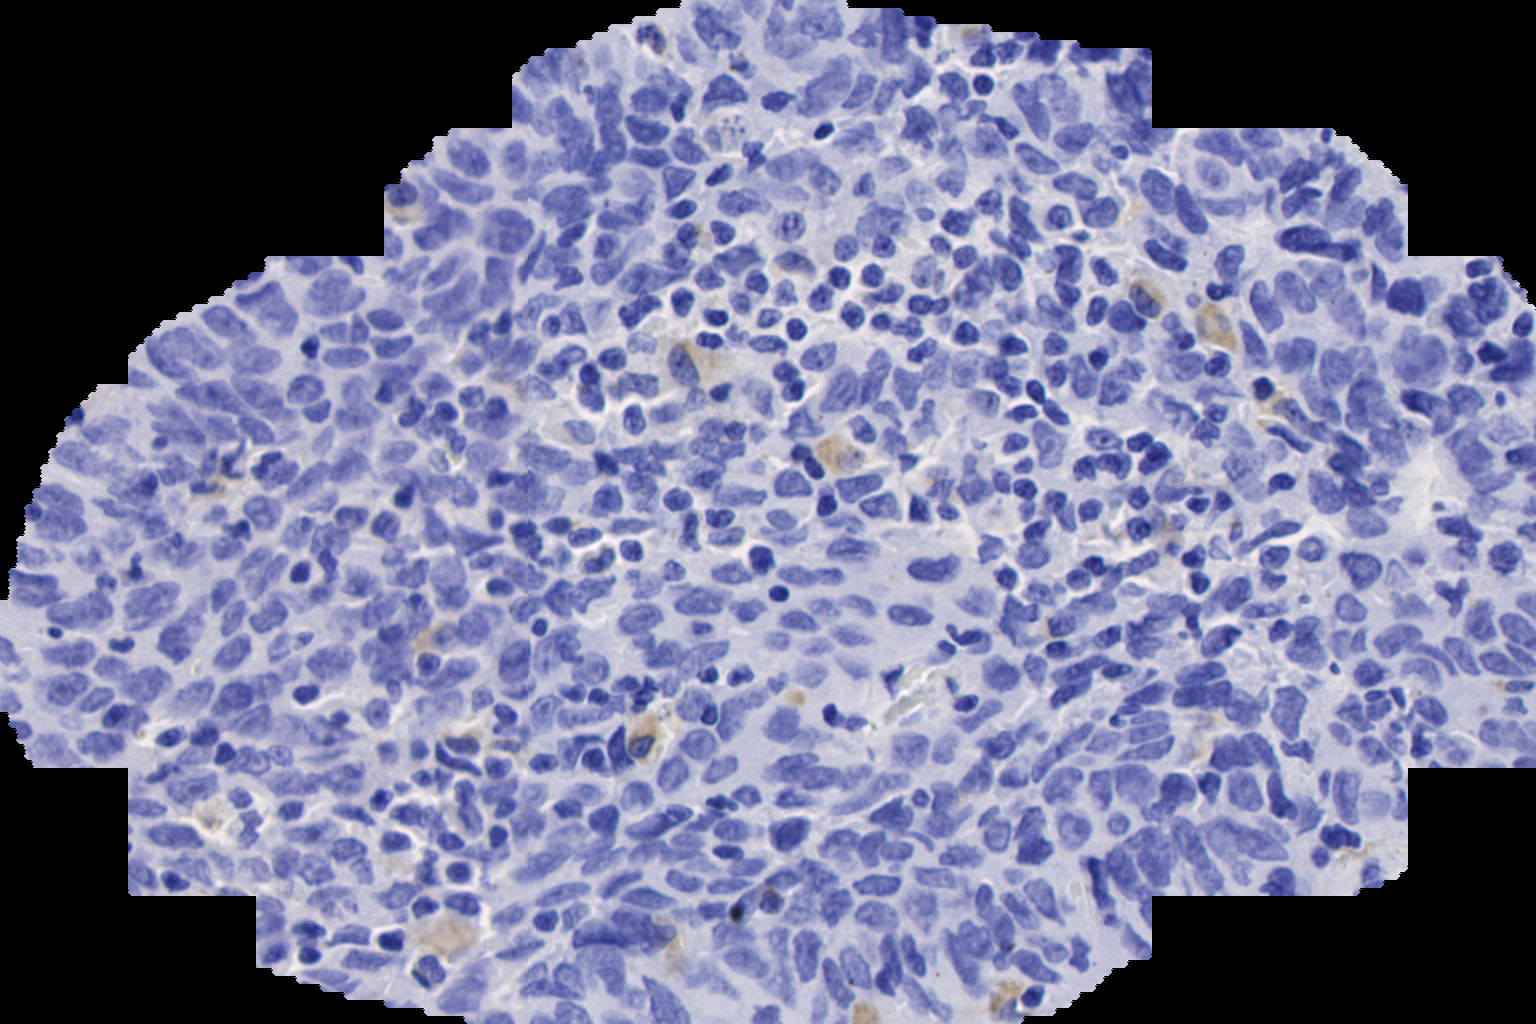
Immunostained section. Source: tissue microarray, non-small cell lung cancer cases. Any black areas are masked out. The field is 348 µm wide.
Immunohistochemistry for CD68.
{"tissue": "tumor"}